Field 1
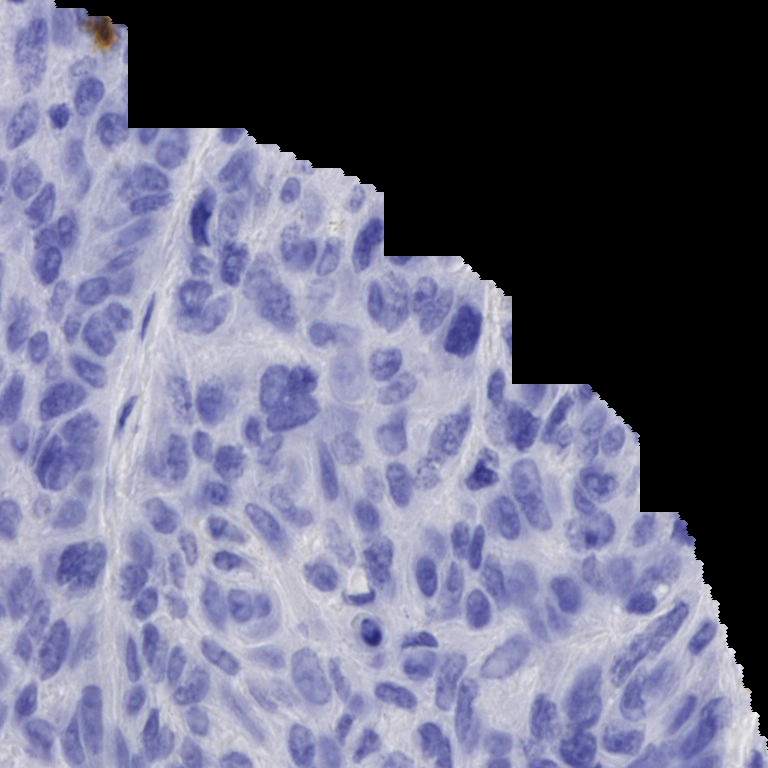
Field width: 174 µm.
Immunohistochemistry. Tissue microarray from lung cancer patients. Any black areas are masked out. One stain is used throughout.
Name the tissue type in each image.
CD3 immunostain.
Tumor cells.
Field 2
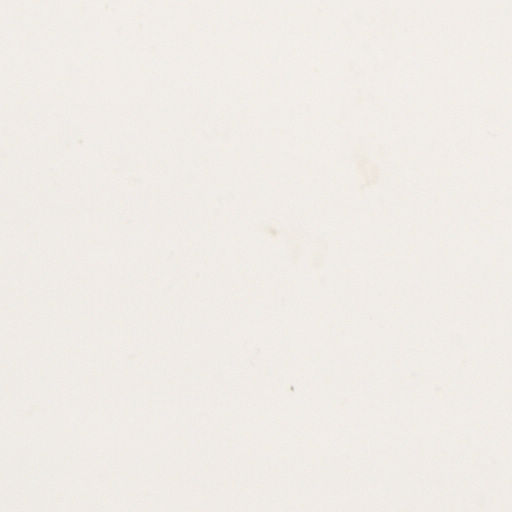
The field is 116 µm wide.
Background.
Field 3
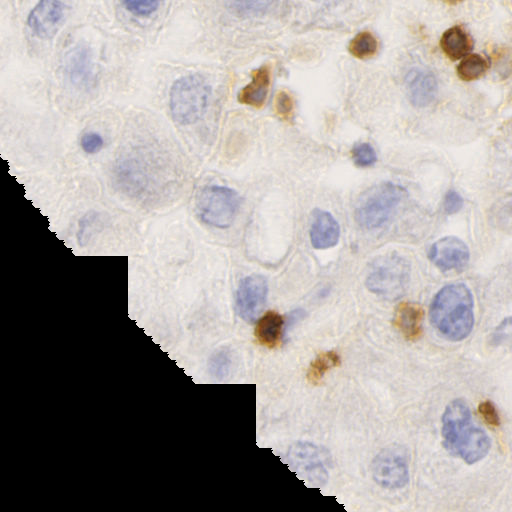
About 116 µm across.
Tumor cells.